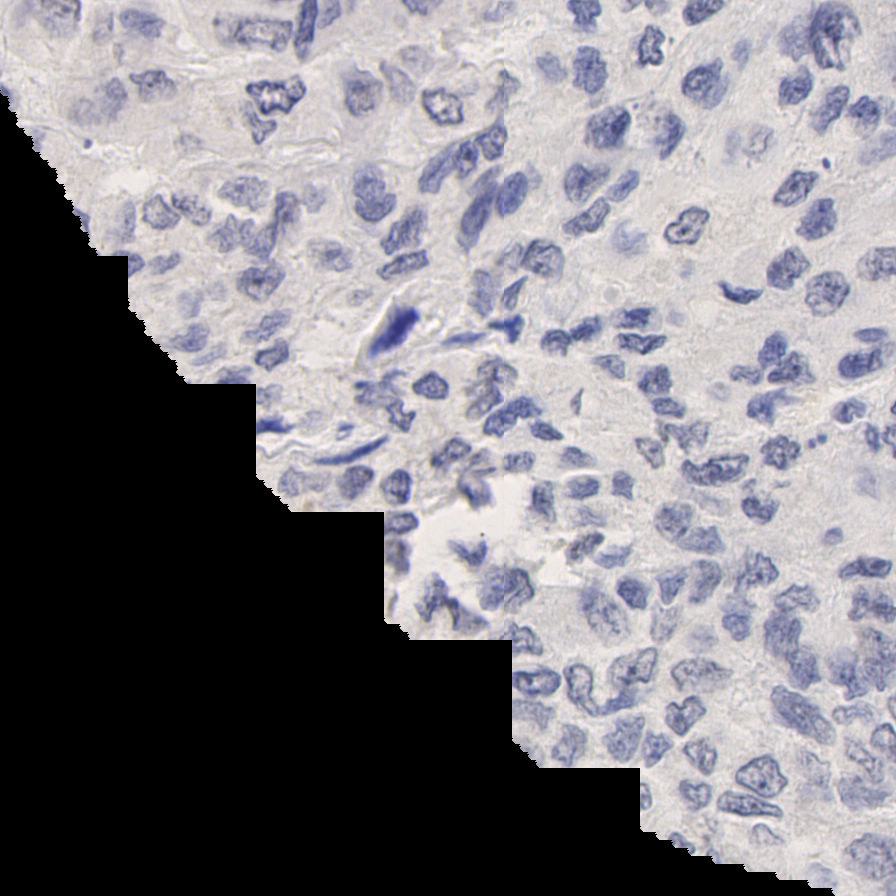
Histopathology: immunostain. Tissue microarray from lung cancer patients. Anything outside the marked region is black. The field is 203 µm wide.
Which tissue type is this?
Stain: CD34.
Tumor tissue.